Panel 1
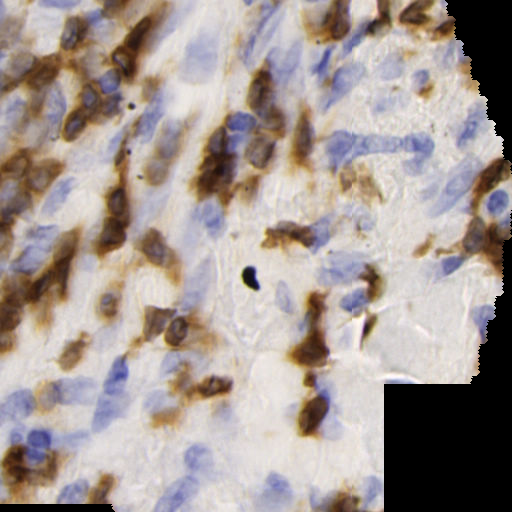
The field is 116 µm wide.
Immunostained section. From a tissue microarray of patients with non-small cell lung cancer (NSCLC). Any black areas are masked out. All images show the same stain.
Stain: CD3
Tissue: immune cells
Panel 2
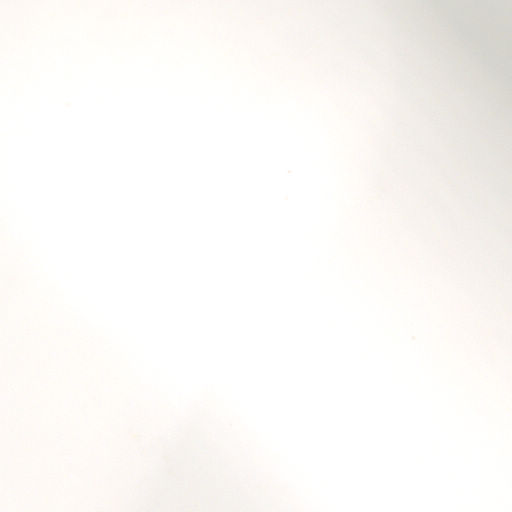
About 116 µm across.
Tissue: background
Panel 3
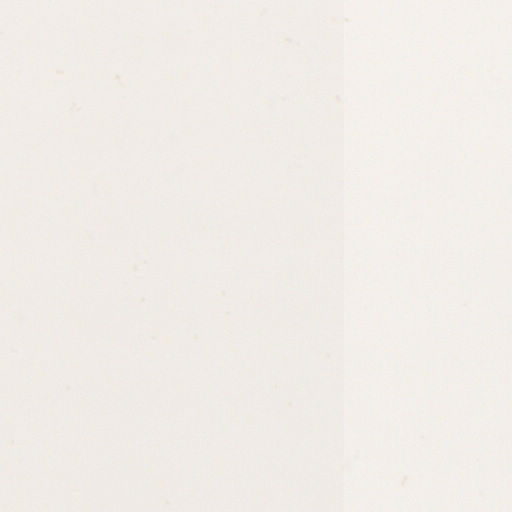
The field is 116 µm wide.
Tissue: background